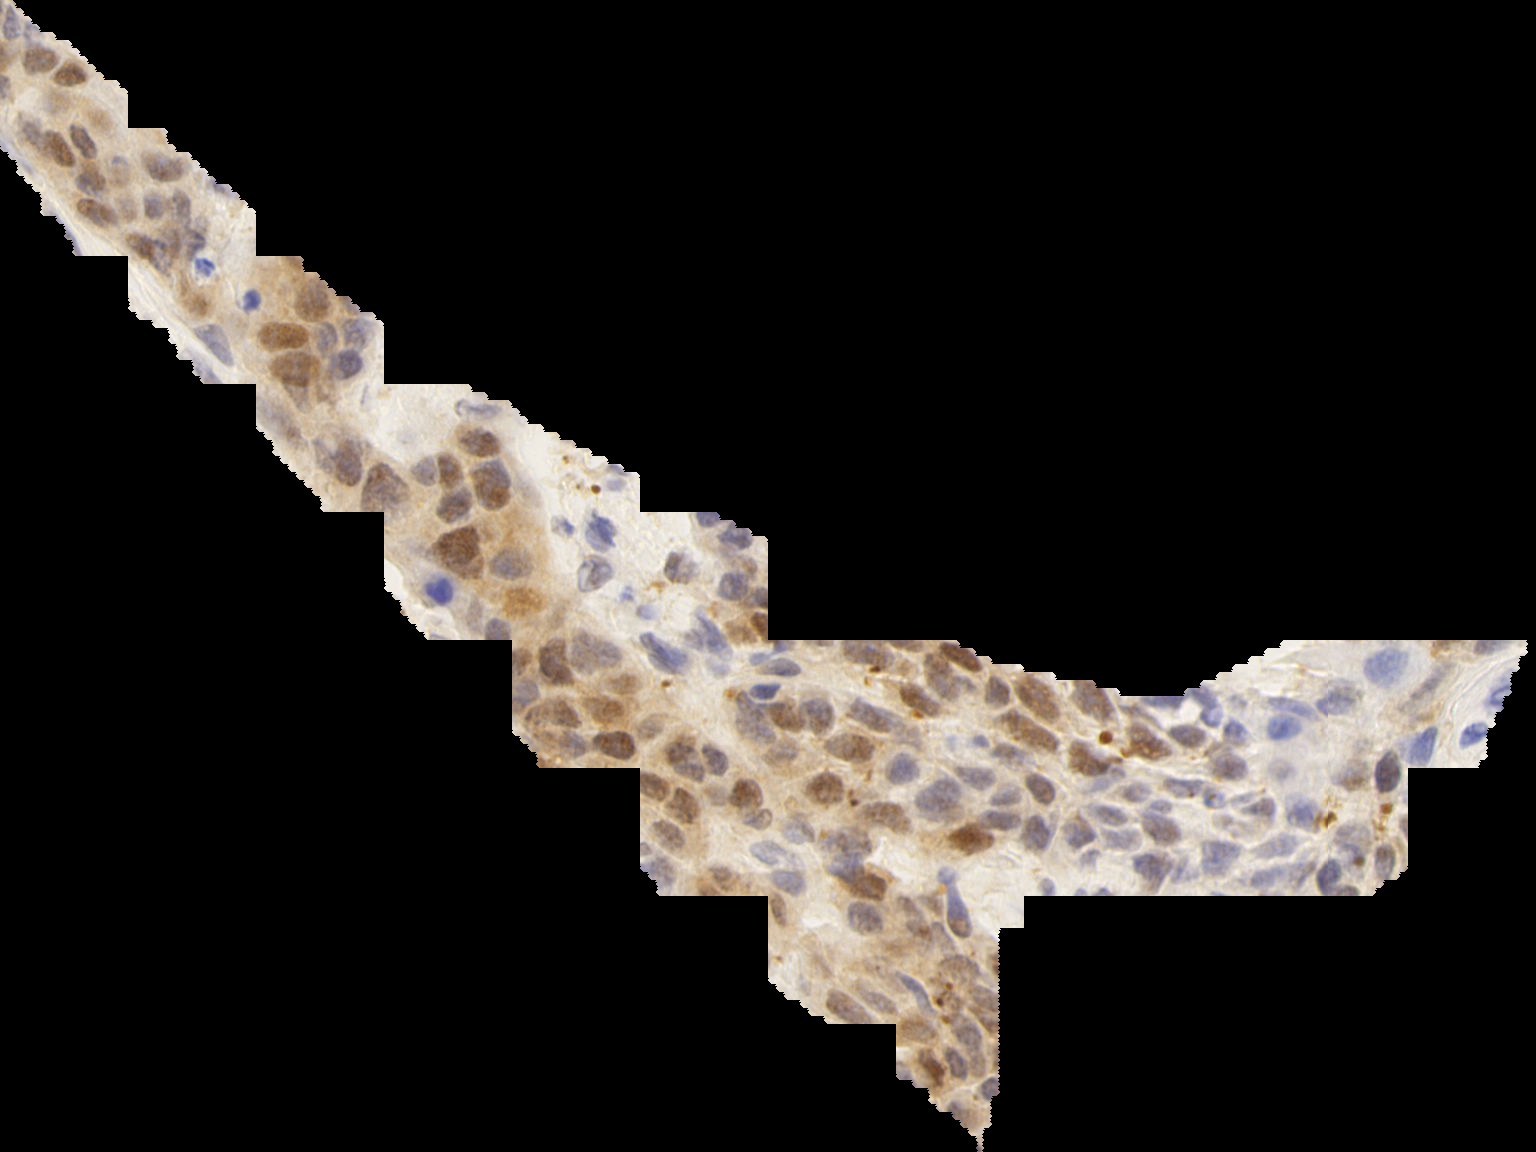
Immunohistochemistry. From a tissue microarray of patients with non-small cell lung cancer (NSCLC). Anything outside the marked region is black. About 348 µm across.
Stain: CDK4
Tissue: tumor